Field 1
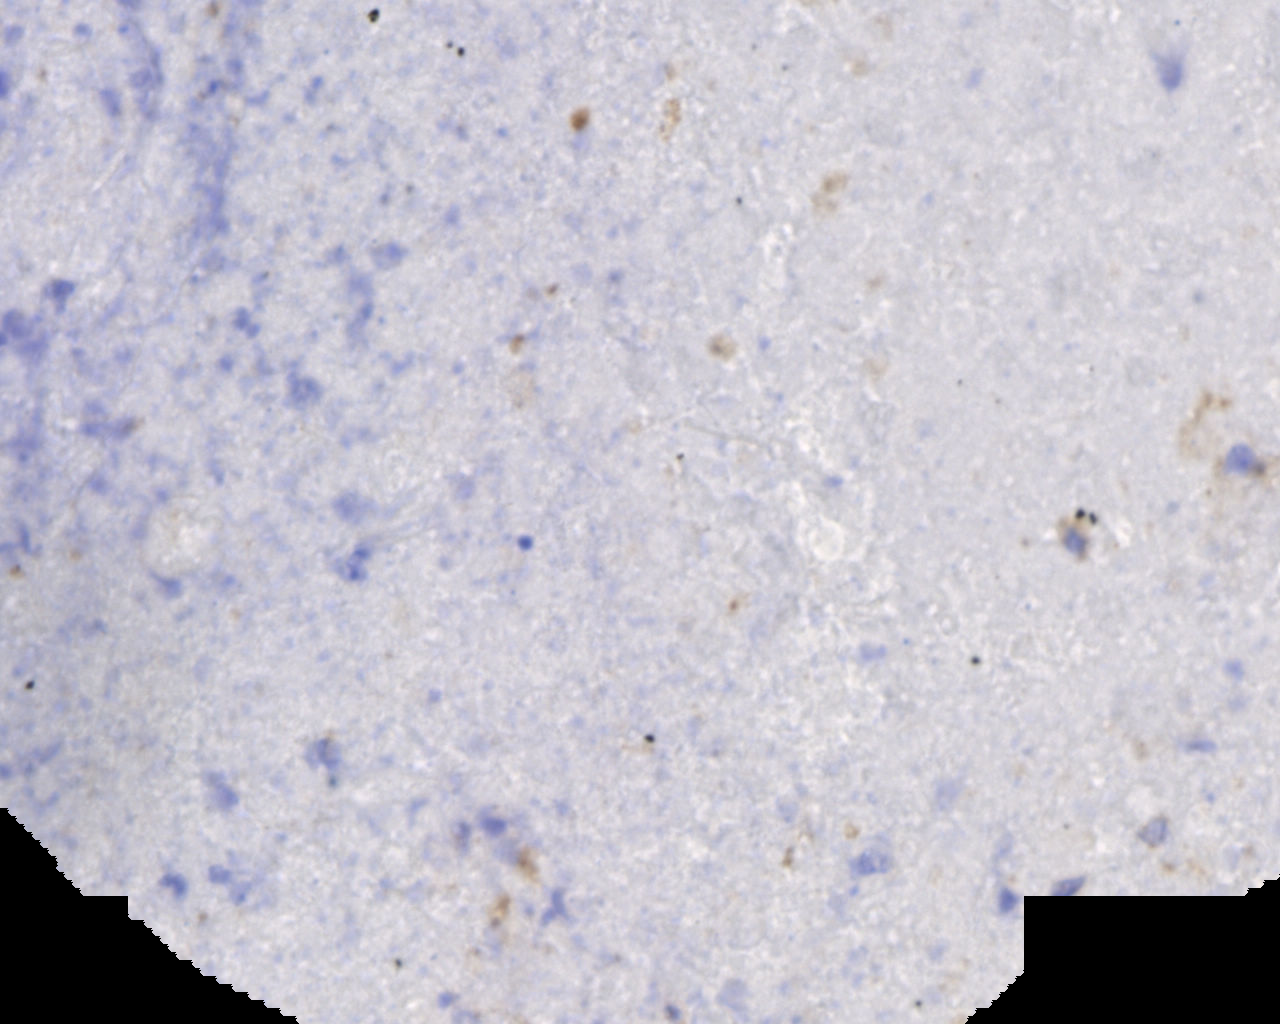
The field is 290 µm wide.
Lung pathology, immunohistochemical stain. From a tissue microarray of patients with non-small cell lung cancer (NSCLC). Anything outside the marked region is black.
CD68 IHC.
Predominantly necrotic tissue.
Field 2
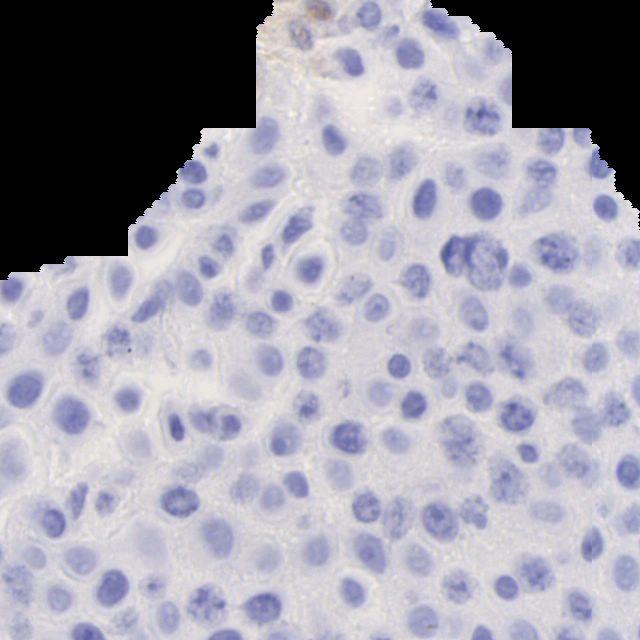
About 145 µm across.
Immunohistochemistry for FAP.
Tissue type: tumor.
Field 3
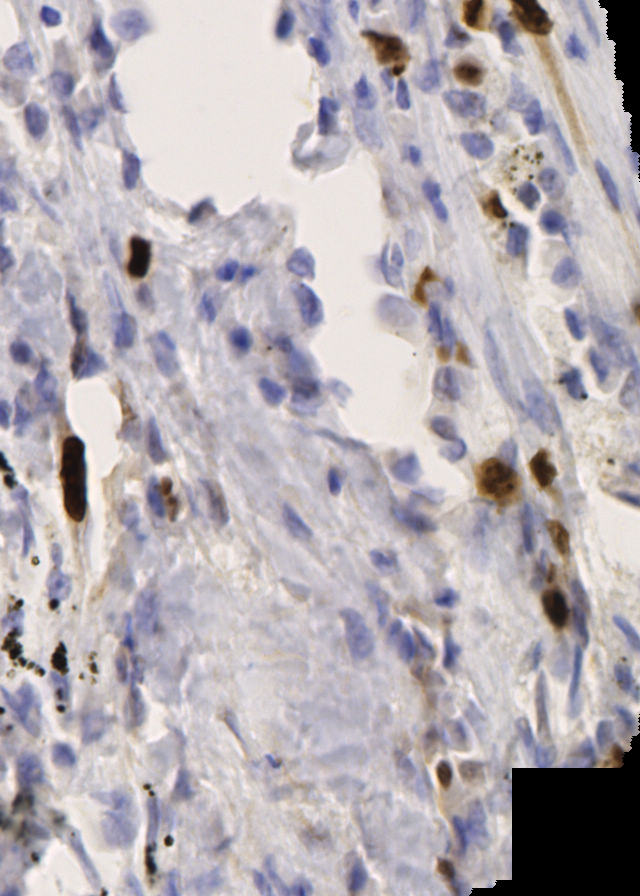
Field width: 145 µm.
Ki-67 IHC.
The region was marked as stromal tissue.
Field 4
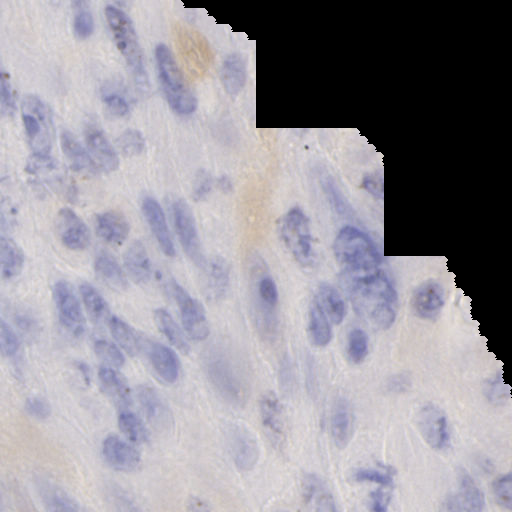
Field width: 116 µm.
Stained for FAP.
Predominantly stromal tissue.